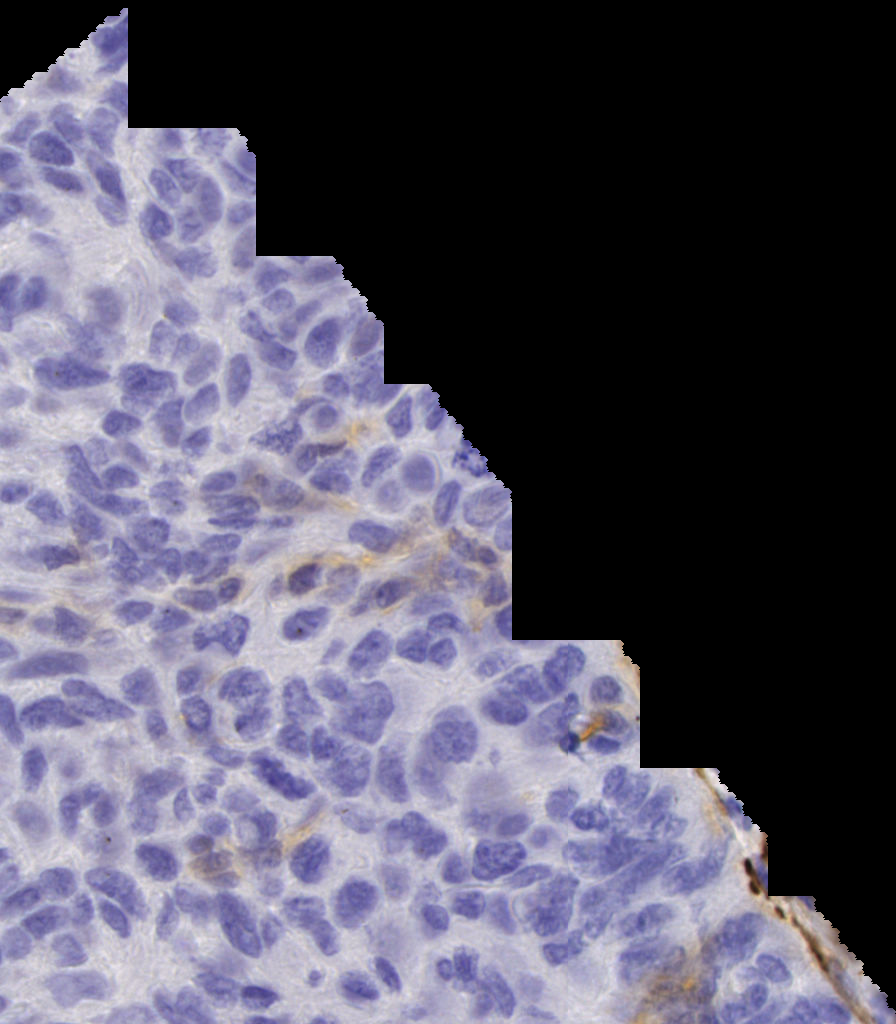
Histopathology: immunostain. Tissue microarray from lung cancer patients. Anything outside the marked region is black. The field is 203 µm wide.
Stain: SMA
Tissue: tumor